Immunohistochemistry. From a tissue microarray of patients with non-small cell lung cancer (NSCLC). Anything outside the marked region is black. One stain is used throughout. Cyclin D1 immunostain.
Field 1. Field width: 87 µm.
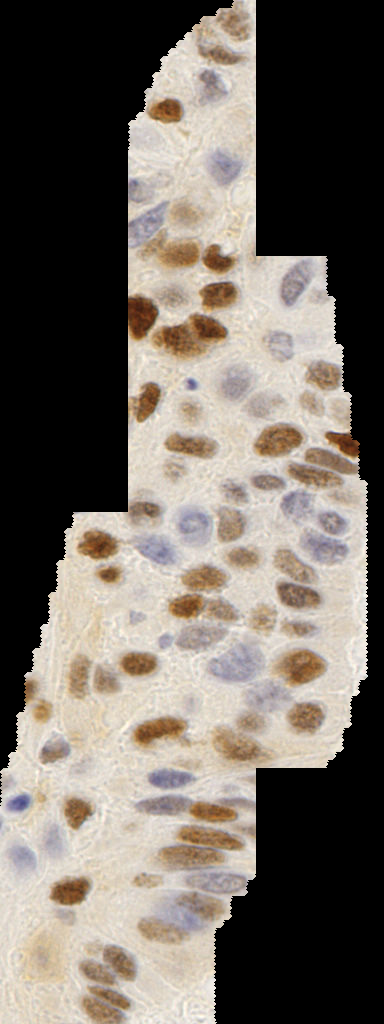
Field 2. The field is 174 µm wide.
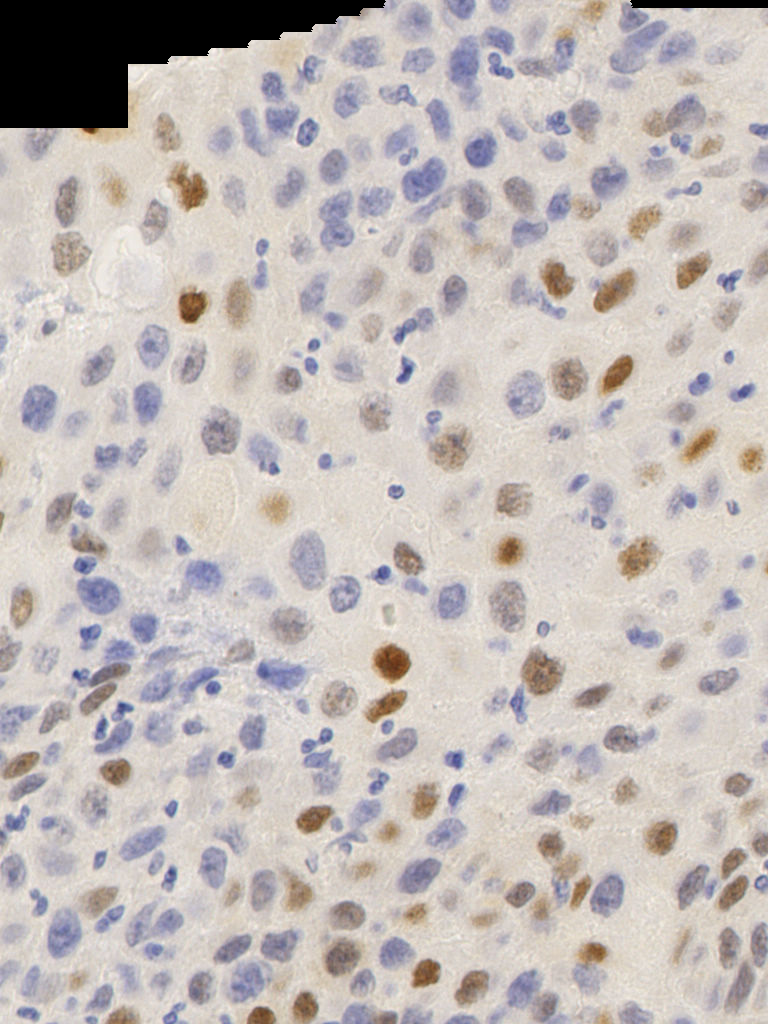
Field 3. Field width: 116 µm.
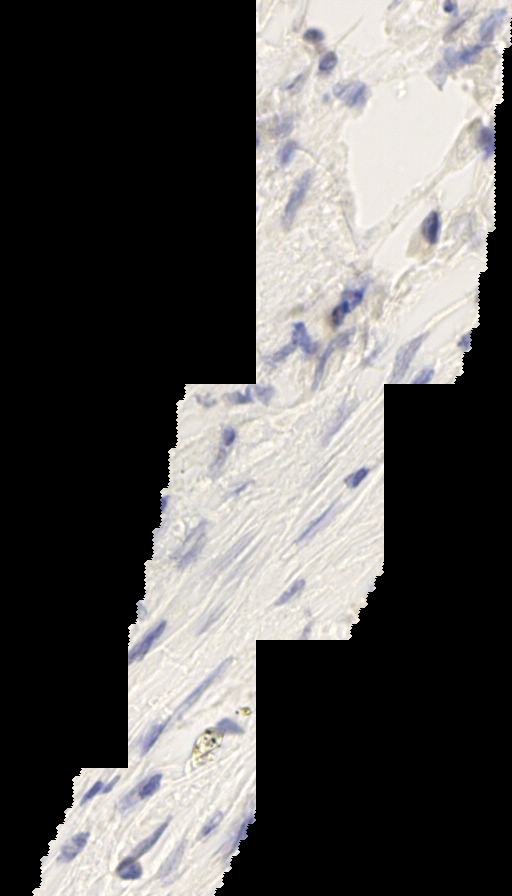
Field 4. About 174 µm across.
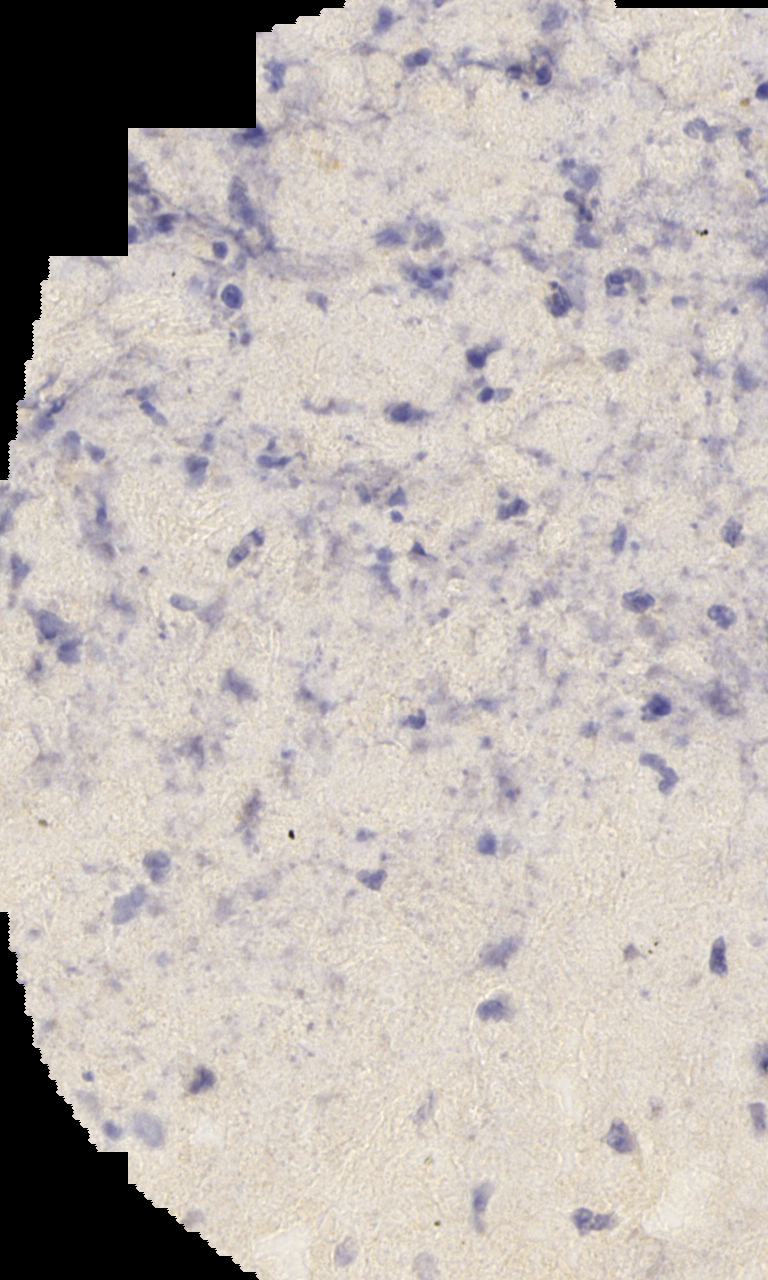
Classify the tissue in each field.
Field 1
Tumor cells.
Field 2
Tumor cells.
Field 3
Stromal tissue.
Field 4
Necrotic tissue.